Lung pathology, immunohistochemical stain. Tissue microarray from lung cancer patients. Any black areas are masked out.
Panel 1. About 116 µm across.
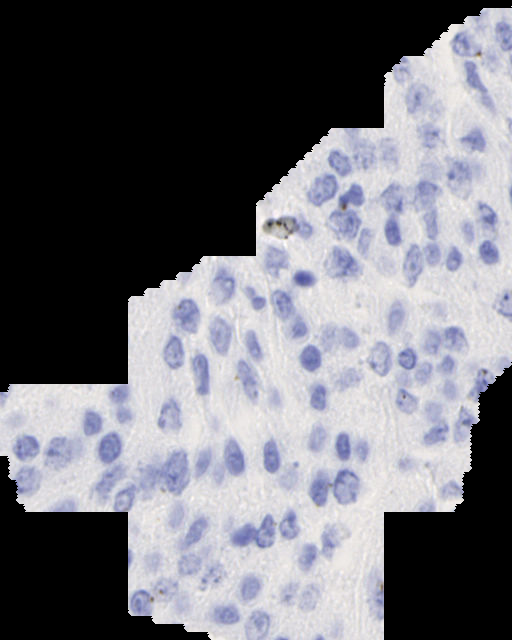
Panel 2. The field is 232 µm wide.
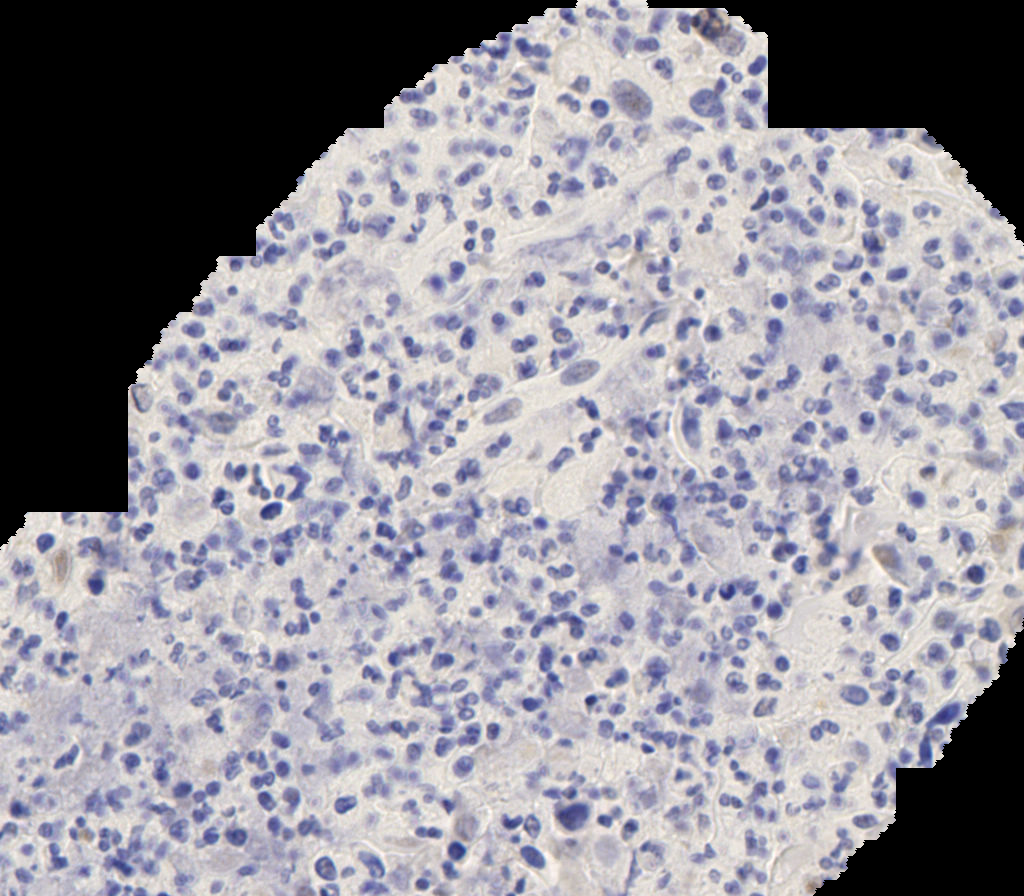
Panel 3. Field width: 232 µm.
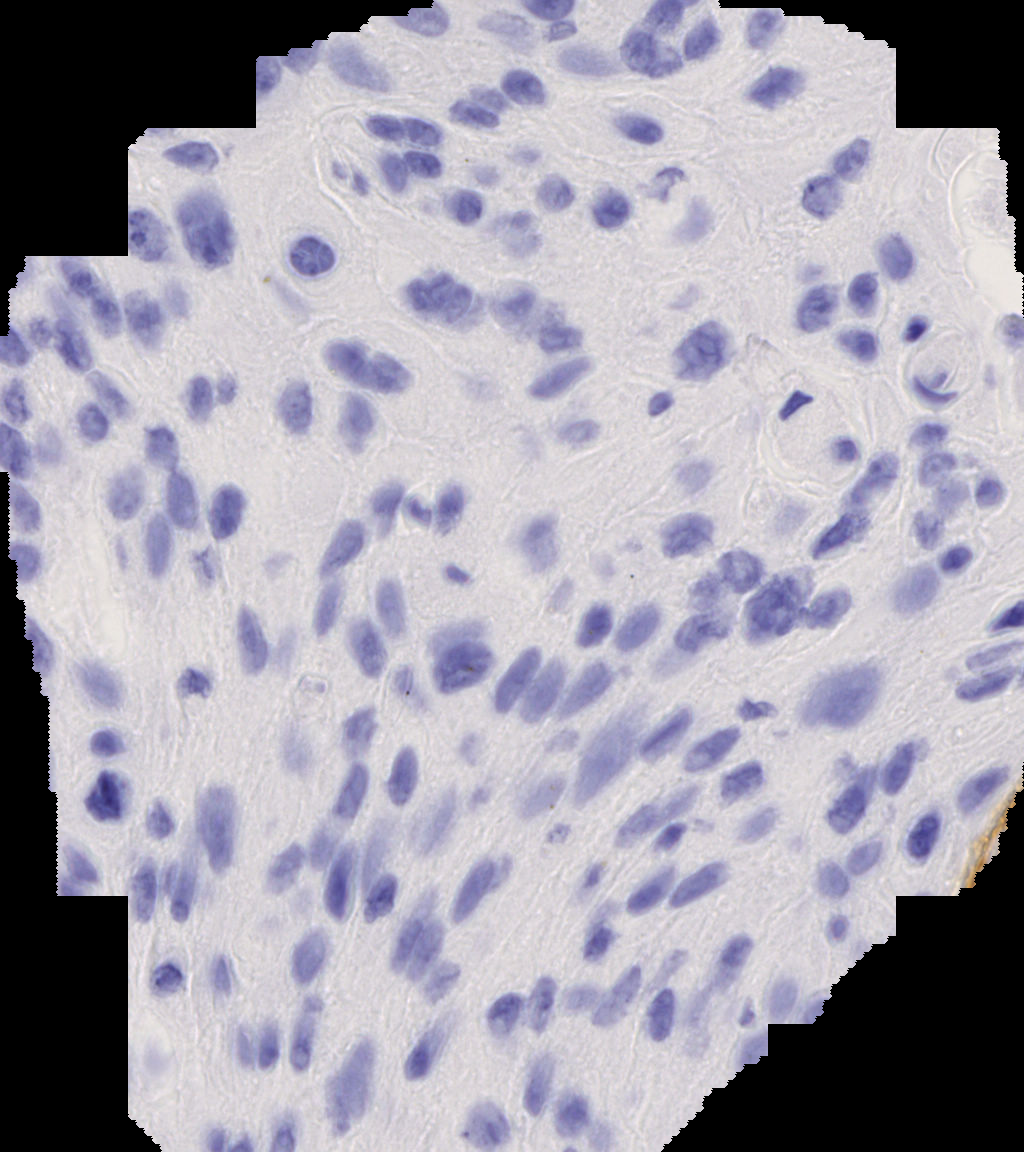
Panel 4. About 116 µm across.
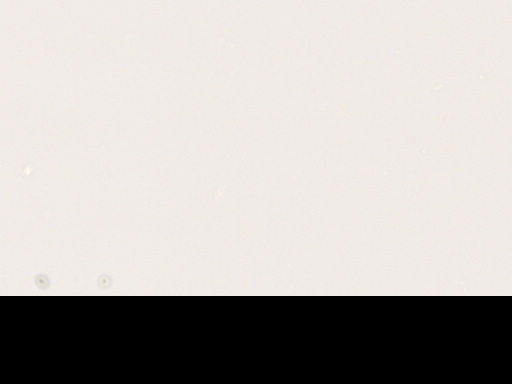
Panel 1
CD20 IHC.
This field shows tumor tissue.
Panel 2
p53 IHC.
This field shows stroma.
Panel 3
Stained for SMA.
Tumor tissue.
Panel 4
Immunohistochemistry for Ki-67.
Background.